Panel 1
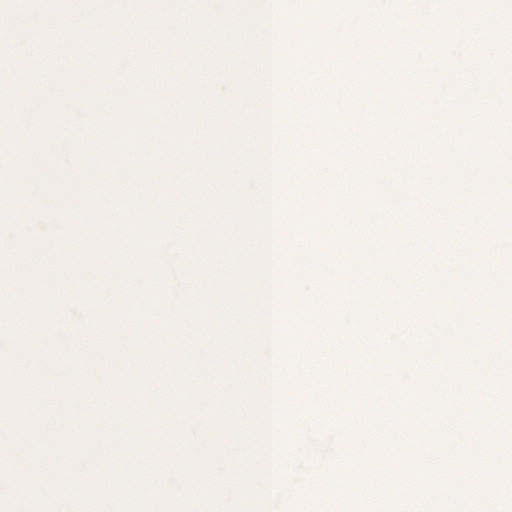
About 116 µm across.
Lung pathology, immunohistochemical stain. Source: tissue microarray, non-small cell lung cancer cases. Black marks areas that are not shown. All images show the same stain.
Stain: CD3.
Labeled "background".
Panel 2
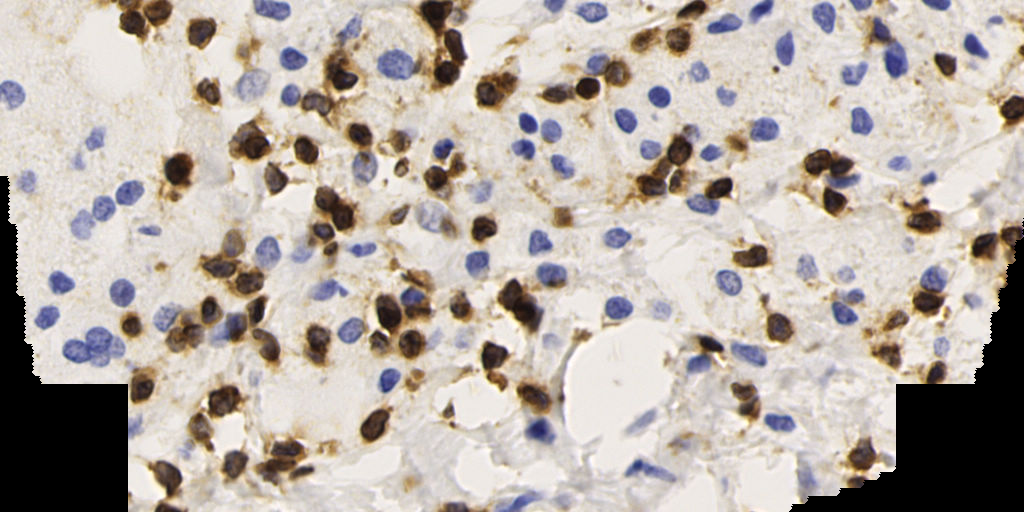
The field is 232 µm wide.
The region was marked as immune cells.
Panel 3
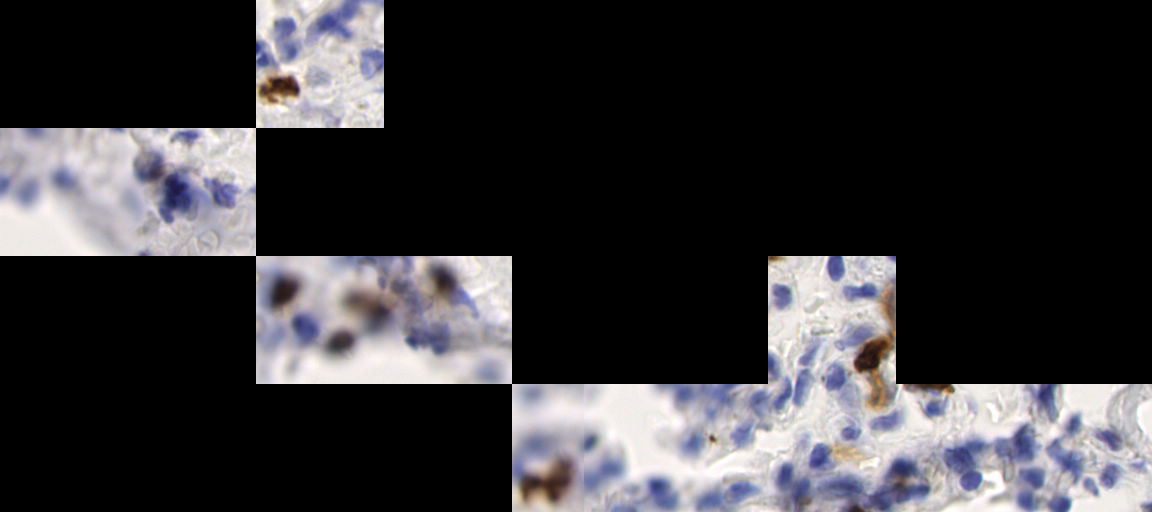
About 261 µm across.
Tissue type: alveolar tissue.